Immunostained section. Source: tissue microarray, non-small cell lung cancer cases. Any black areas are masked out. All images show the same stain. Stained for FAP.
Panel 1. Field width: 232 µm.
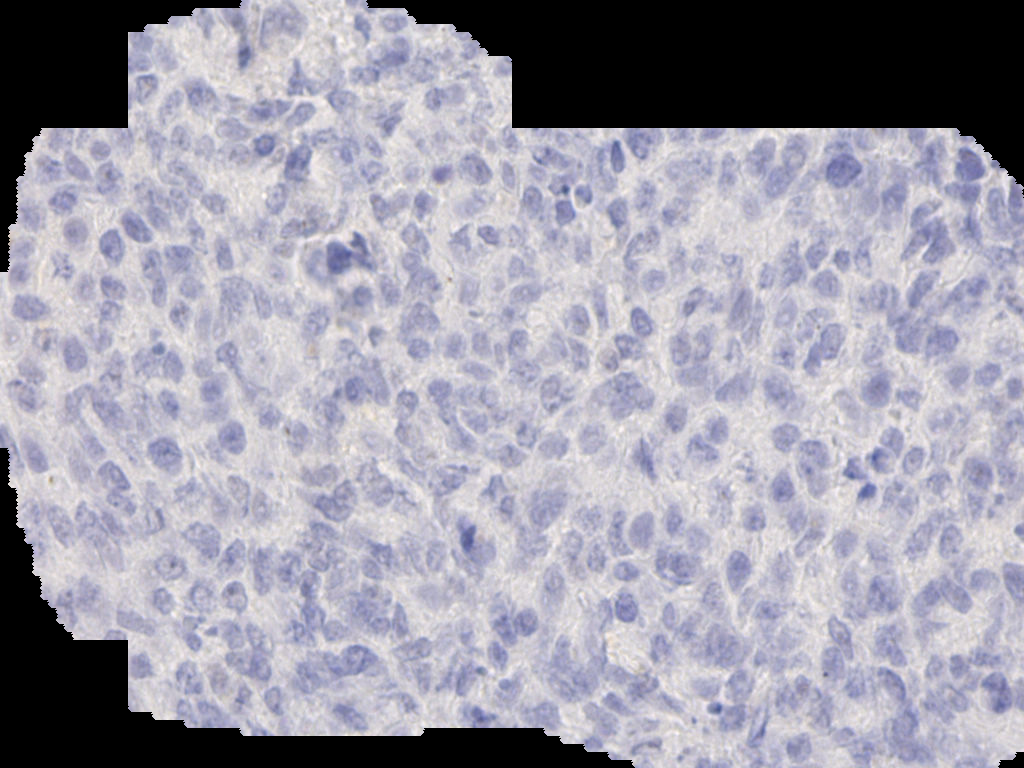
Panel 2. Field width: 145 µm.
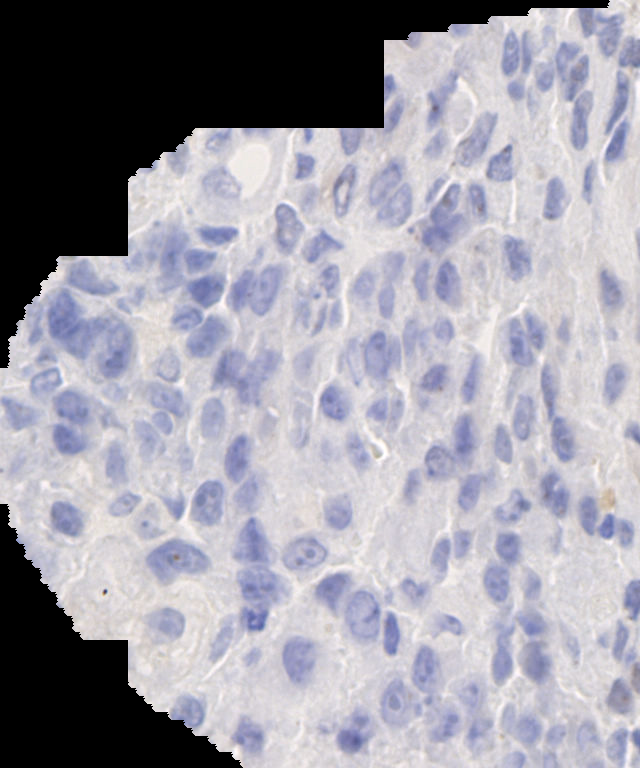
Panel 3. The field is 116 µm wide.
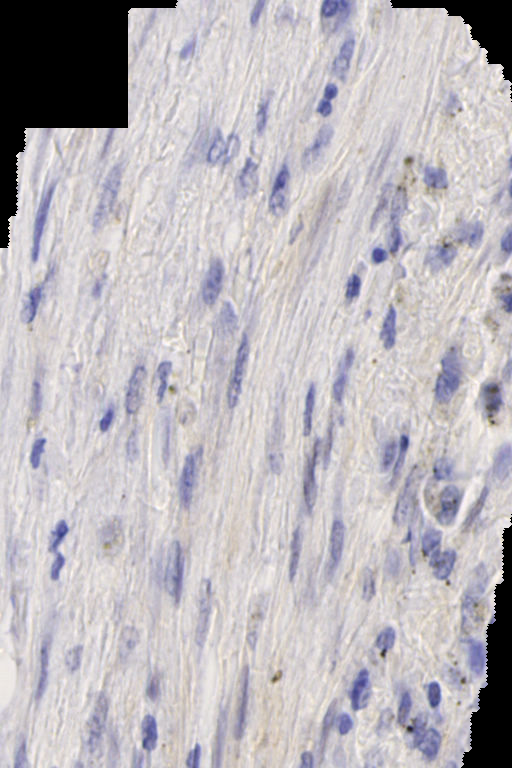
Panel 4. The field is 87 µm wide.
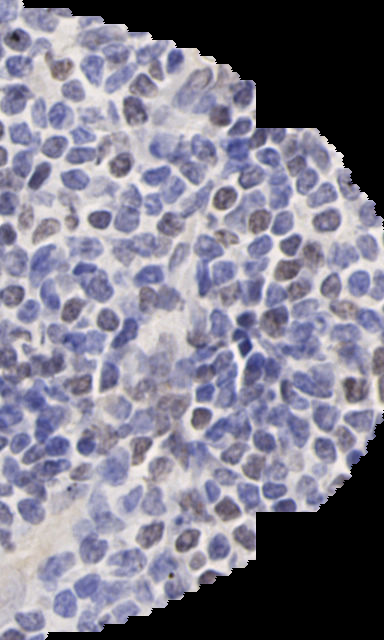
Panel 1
The region was marked as tumor.
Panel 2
Tissue type: tumor.
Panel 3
Tissue type: stroma.
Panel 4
Immune cells.